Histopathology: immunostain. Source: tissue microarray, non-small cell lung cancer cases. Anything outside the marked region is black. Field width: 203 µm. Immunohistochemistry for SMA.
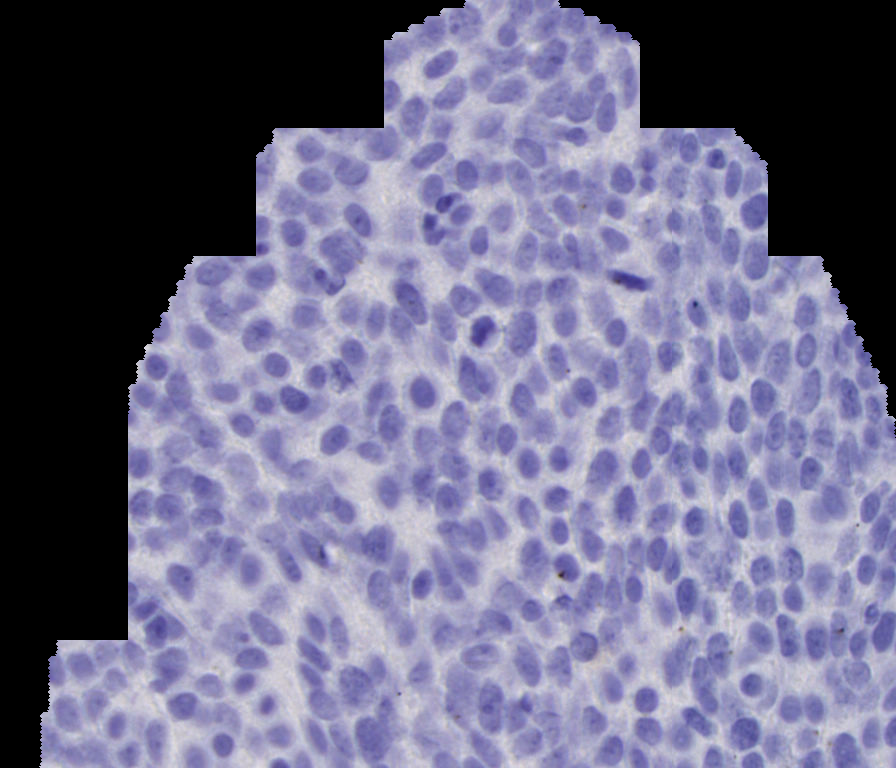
Tissue: tumor